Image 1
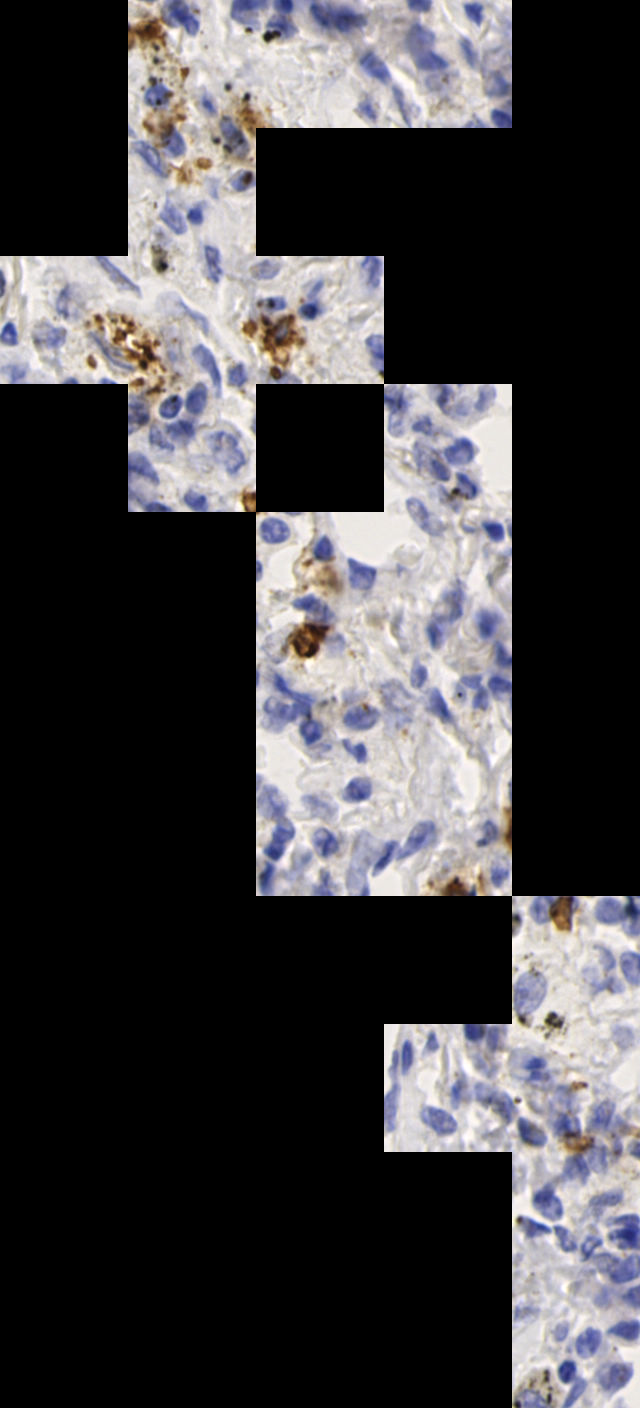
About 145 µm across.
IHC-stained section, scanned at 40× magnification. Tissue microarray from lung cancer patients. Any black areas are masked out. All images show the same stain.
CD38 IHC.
Tissue type: alveolar tissue.
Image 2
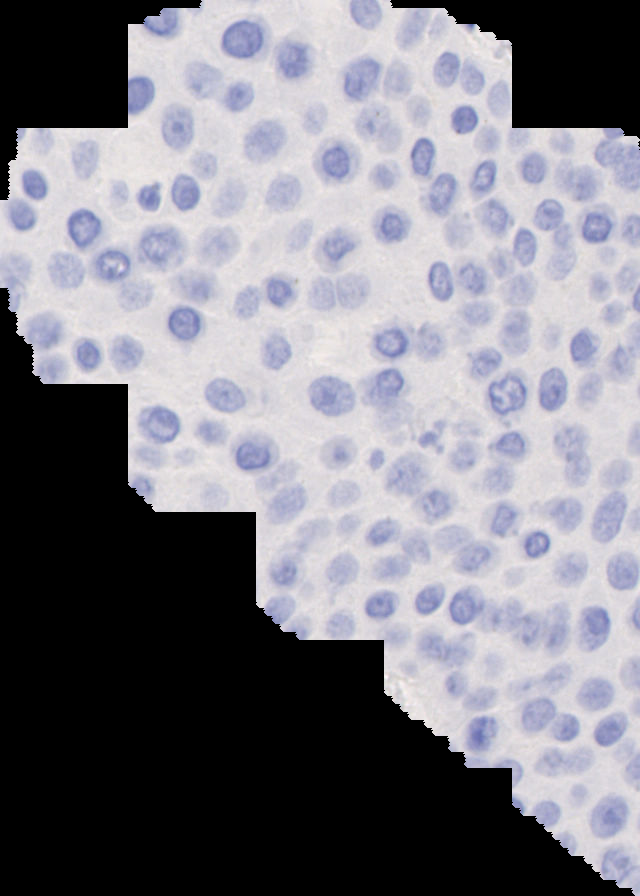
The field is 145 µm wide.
The region was marked as tumor tissue.
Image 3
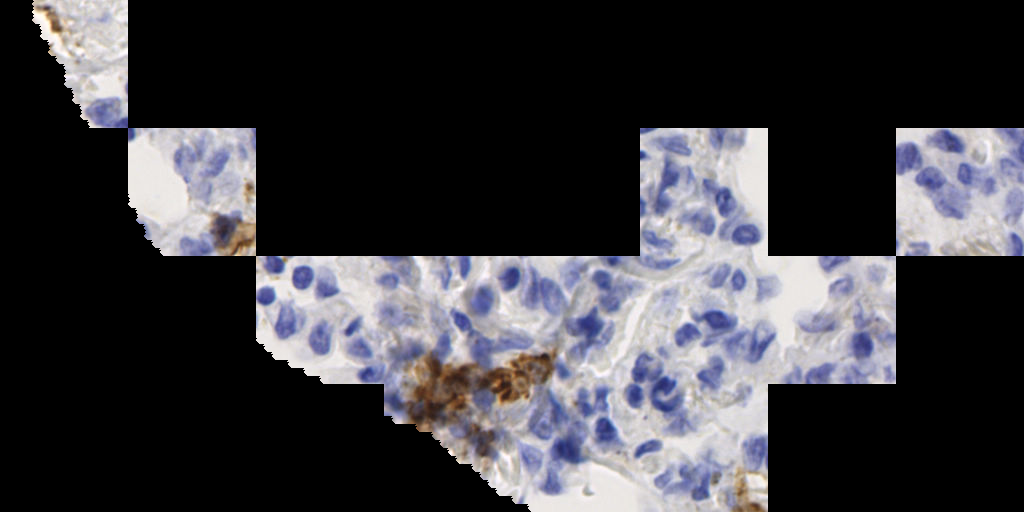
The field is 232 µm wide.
Tissue type: alveolar tissue.